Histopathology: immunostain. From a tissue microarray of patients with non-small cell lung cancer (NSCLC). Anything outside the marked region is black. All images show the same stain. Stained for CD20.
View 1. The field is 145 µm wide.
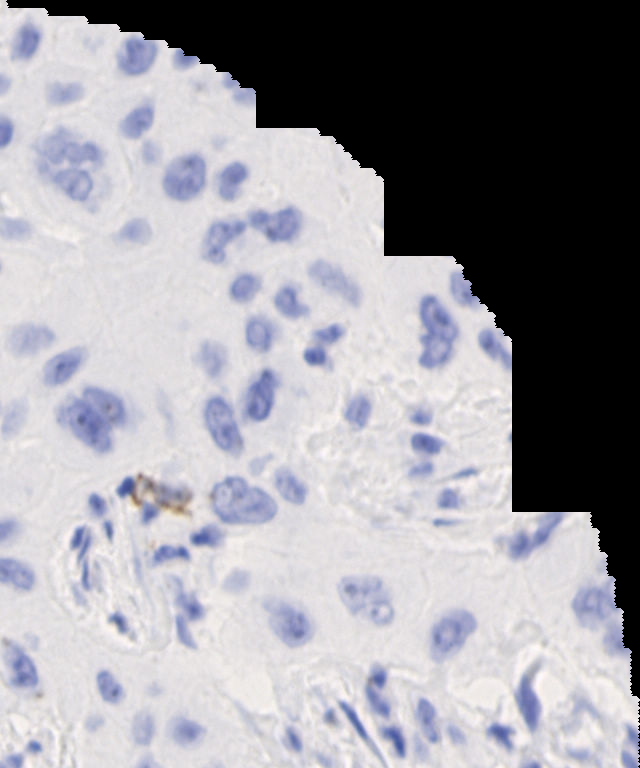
Tissue: tumor
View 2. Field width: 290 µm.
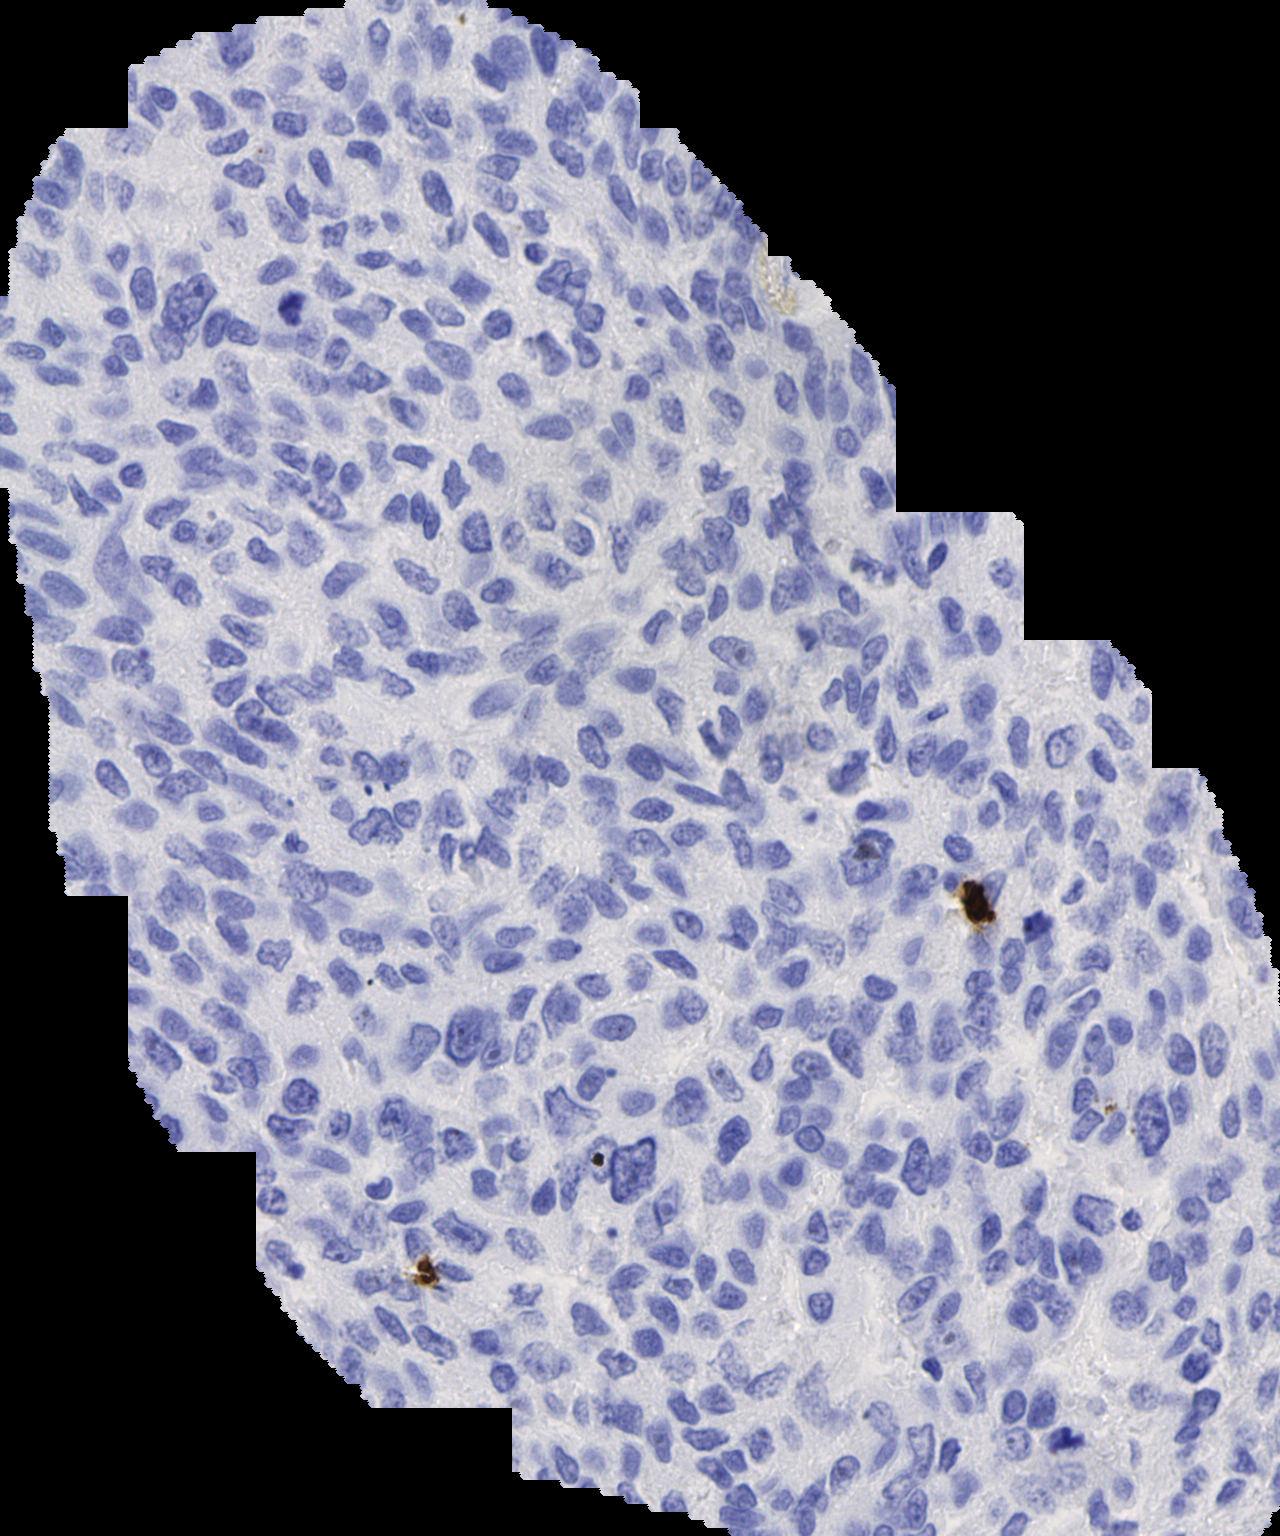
Tissue: tumor